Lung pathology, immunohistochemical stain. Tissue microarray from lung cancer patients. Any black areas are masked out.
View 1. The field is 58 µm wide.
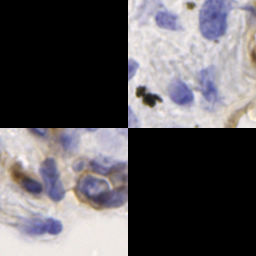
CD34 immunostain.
Alveoli.
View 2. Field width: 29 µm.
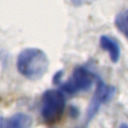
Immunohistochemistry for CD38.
The region was marked as alveoli.